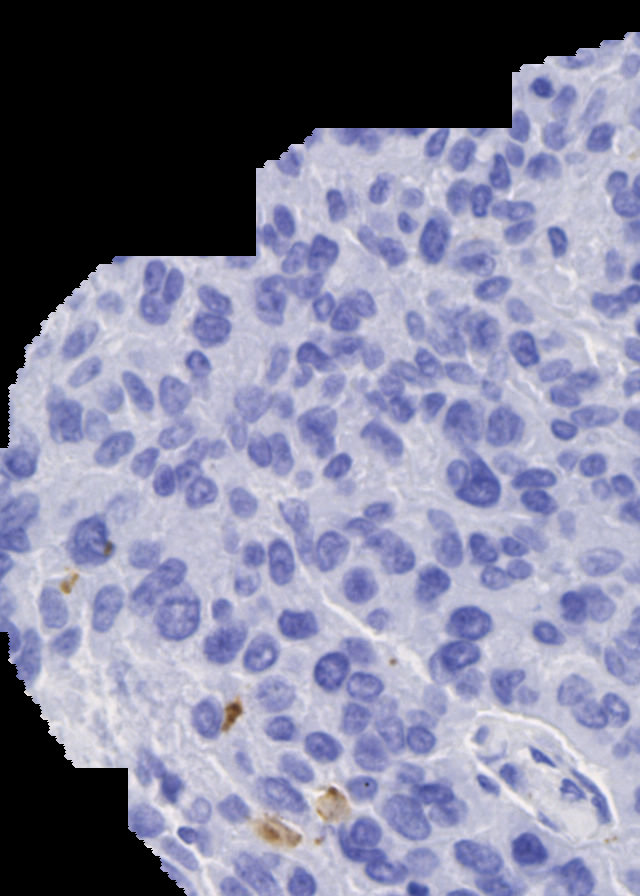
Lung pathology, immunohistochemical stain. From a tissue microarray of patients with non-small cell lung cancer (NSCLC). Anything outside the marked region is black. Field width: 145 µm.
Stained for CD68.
This field shows tumor.